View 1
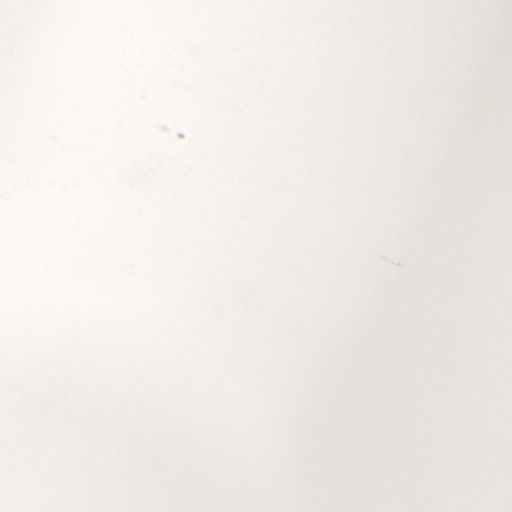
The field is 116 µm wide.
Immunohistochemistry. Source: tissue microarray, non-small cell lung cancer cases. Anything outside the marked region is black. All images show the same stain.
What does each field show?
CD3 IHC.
Background.
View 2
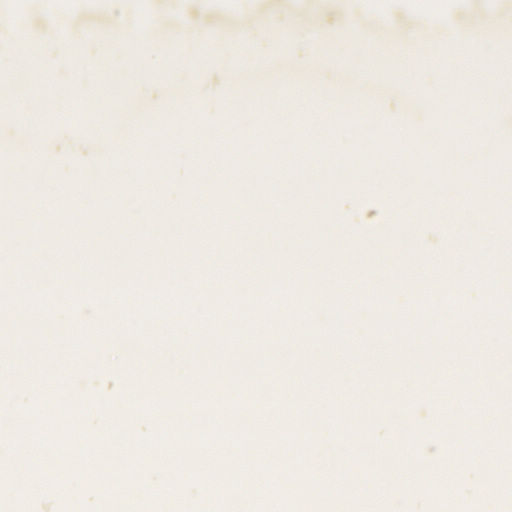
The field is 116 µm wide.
Background.
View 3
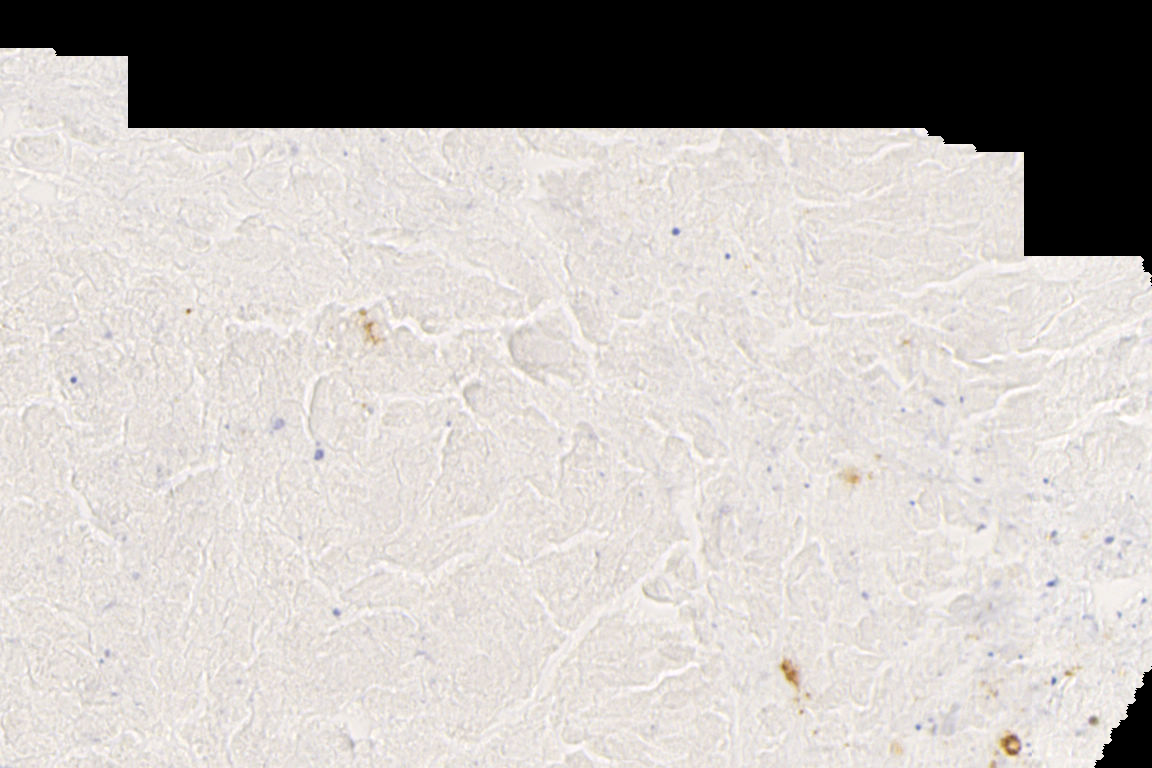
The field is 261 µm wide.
Necrosis.